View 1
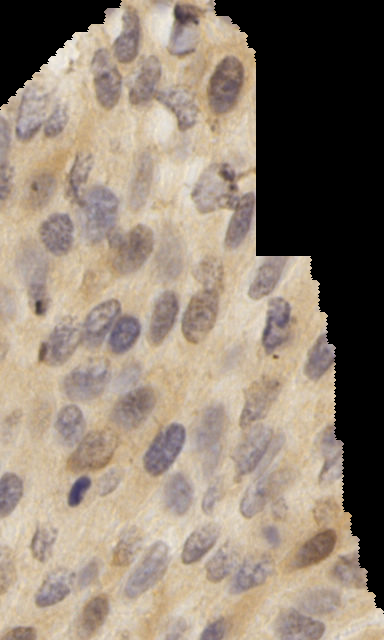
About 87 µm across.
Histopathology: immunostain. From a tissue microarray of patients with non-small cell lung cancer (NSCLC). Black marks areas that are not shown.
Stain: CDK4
Tissue: tumor
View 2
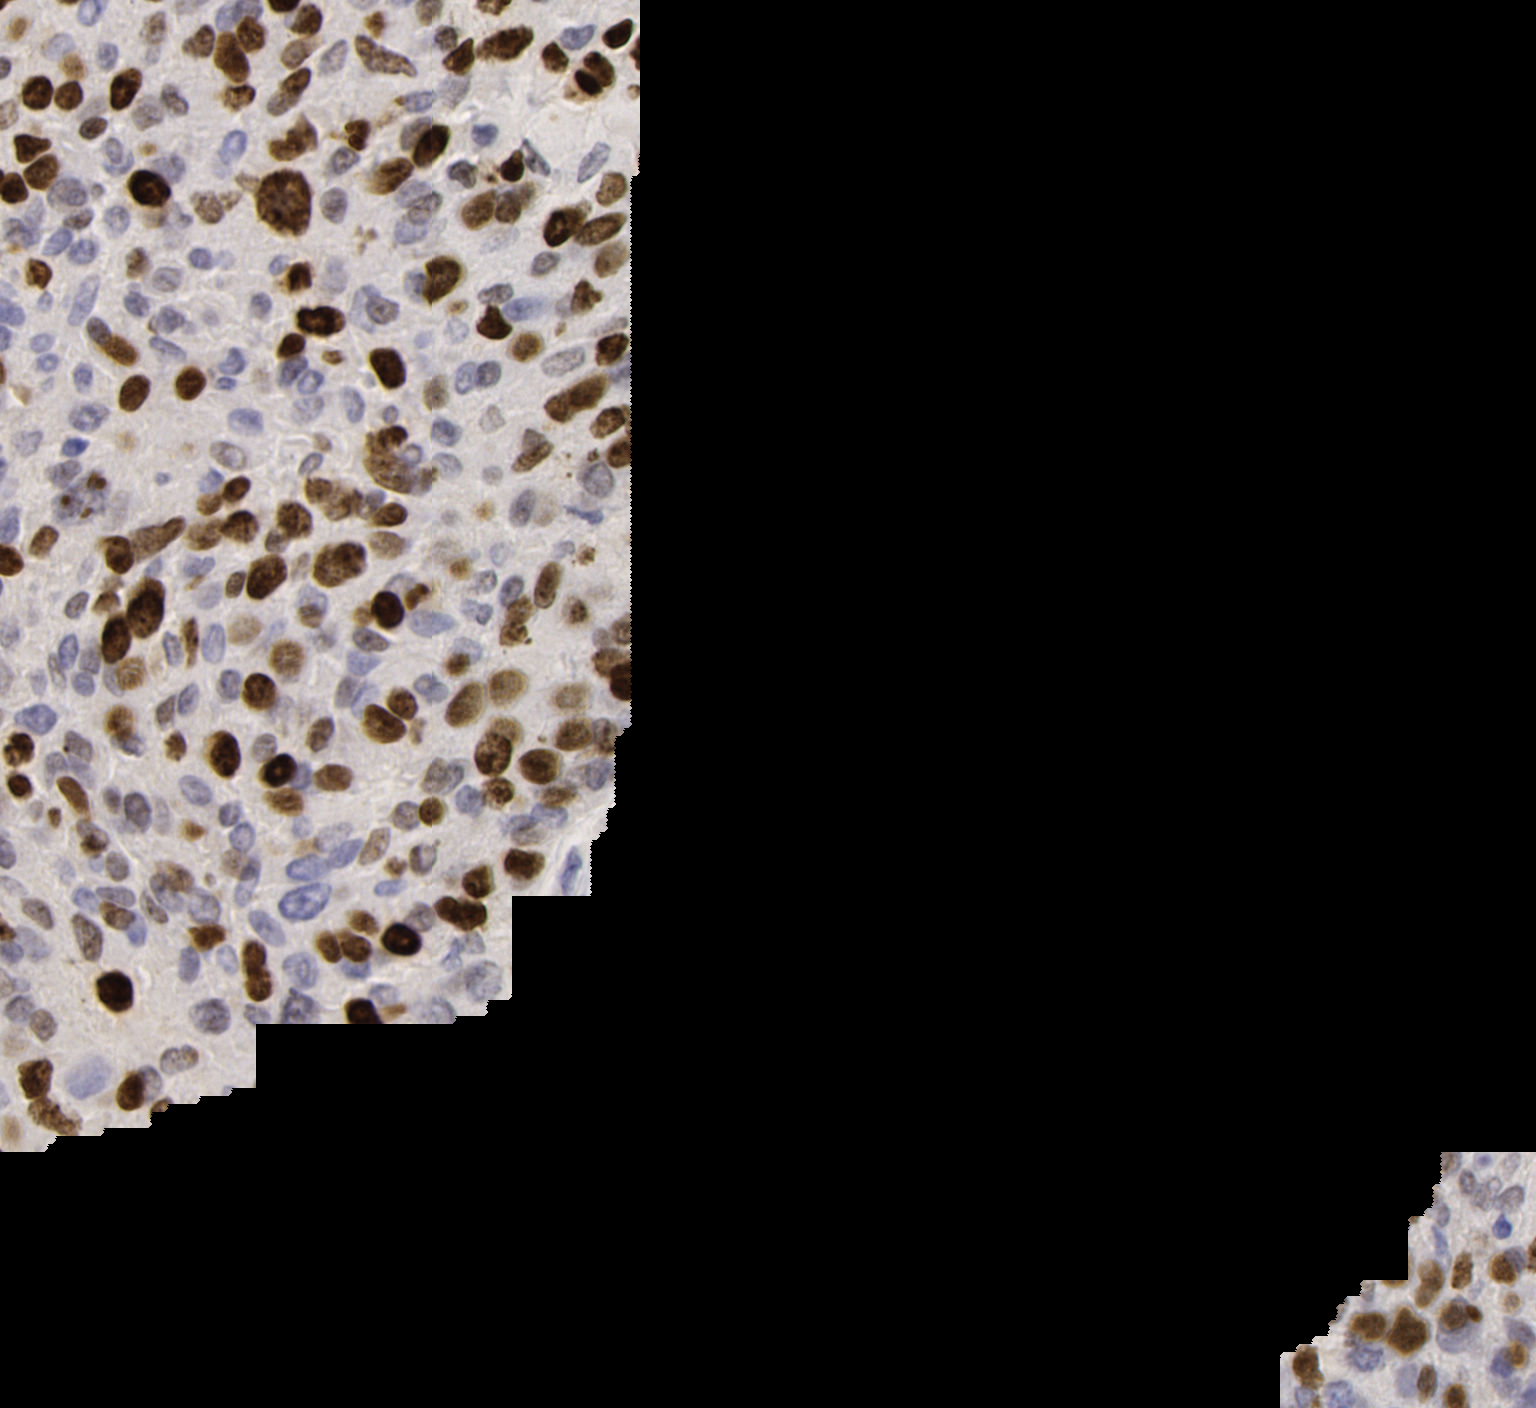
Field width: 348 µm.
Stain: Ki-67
Tissue: tumor
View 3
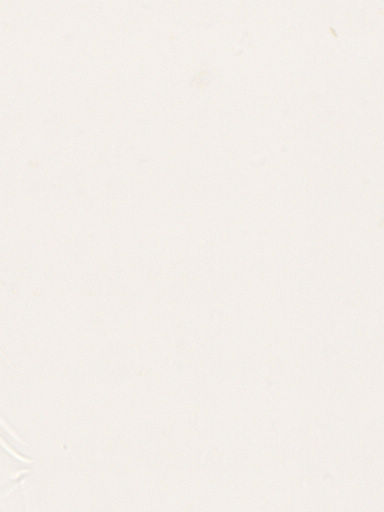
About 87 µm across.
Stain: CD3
Tissue: background